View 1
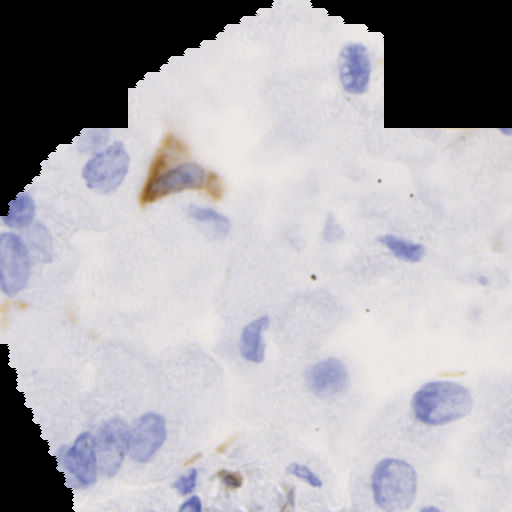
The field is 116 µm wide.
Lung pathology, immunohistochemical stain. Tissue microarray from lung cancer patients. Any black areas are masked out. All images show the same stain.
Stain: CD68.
The region was marked as tumor tissue.
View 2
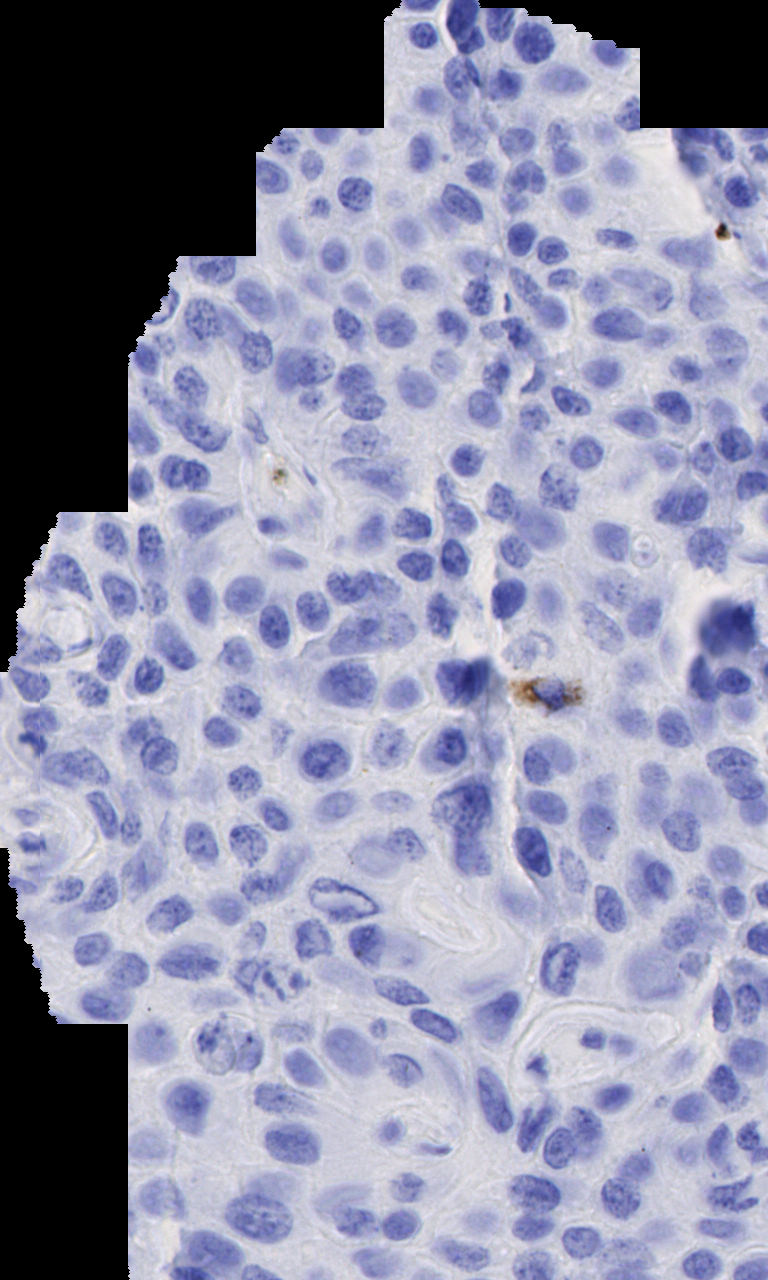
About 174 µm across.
Tissue type: tumor tissue.
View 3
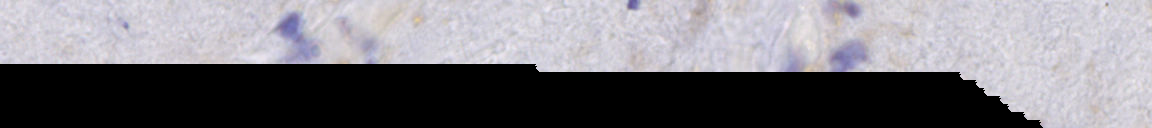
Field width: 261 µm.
Predominantly necrosis.